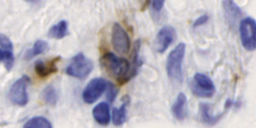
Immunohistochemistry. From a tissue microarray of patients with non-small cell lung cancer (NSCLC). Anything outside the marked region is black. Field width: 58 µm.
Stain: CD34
Tissue: alveoli